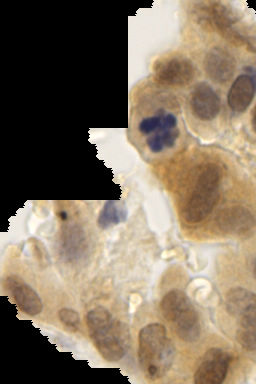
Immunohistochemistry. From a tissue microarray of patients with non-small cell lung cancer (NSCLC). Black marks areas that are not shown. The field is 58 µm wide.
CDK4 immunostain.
The region was marked as tumor cells.